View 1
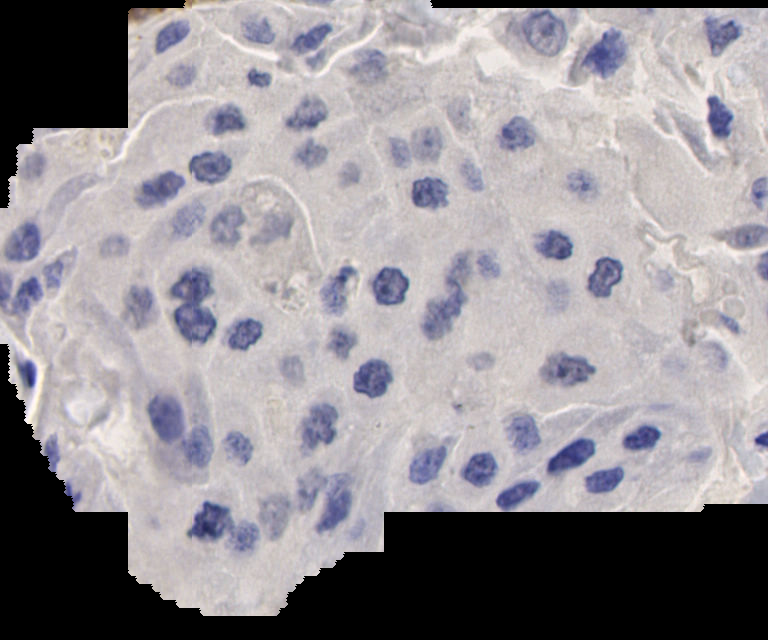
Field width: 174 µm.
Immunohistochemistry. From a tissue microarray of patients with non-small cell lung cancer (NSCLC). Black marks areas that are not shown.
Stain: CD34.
Tissue type: tumor.
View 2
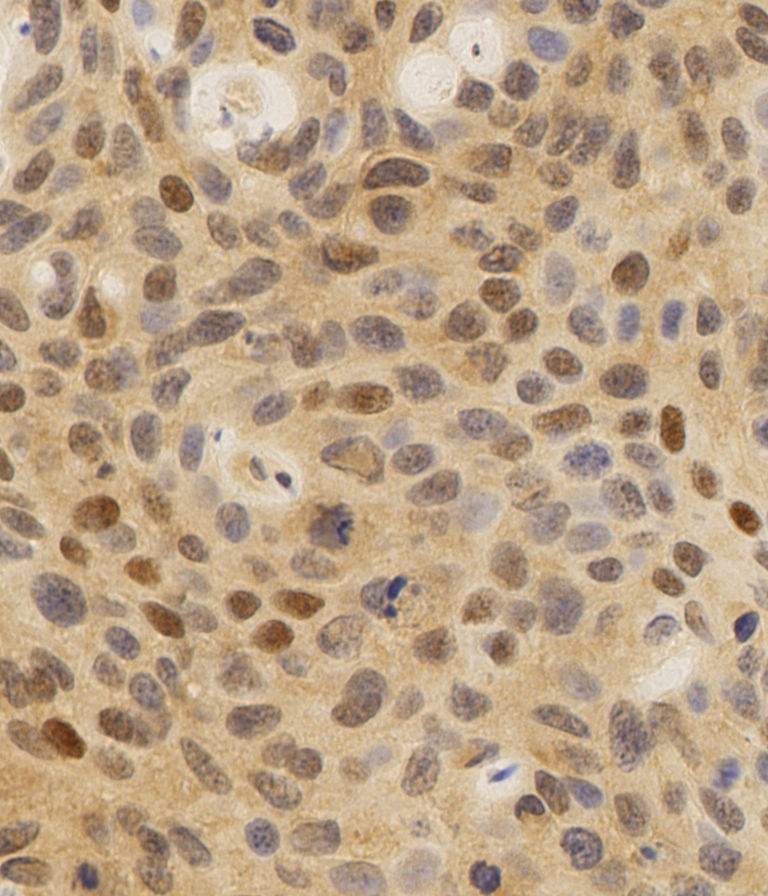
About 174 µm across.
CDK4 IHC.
The field consists mainly of tumor.
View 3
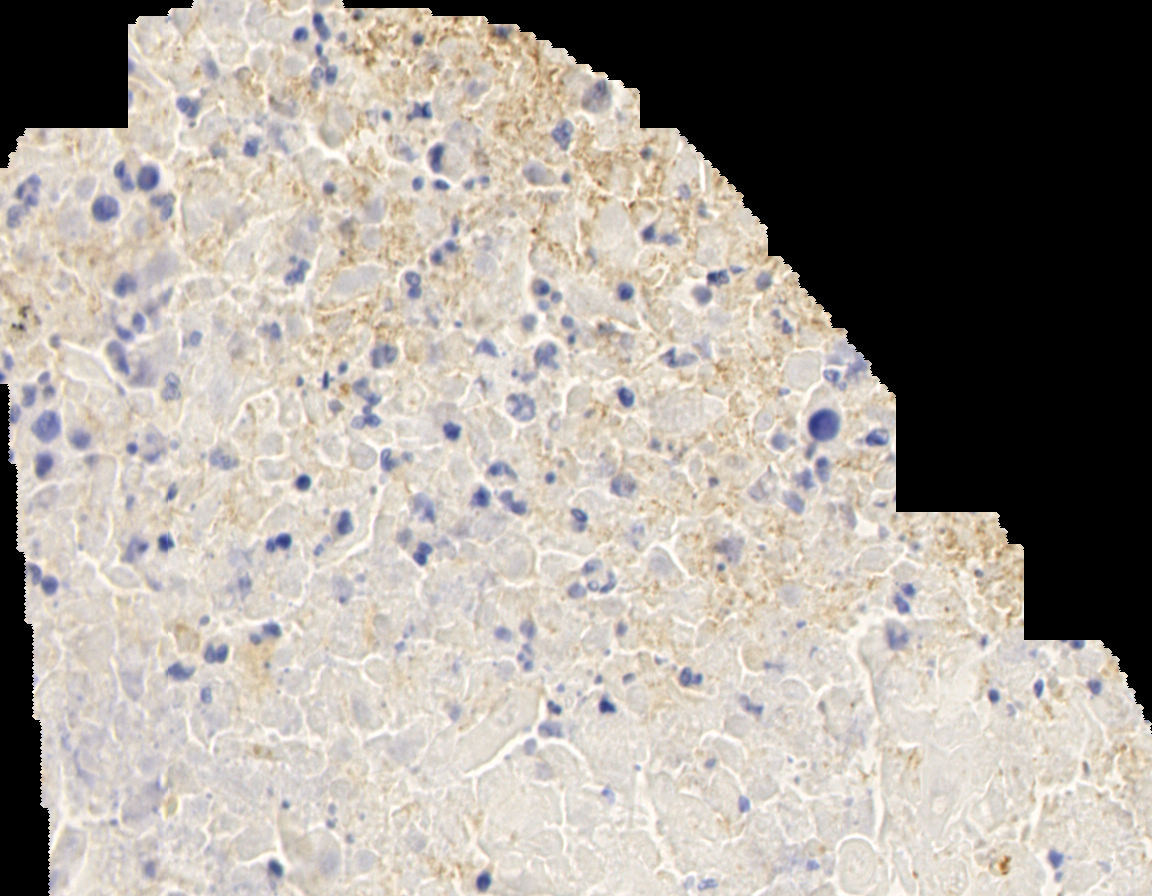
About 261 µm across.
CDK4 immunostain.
The field consists mainly of necrosis.